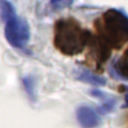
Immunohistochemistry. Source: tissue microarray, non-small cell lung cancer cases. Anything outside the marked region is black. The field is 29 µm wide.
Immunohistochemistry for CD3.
Predominantly alveoli.